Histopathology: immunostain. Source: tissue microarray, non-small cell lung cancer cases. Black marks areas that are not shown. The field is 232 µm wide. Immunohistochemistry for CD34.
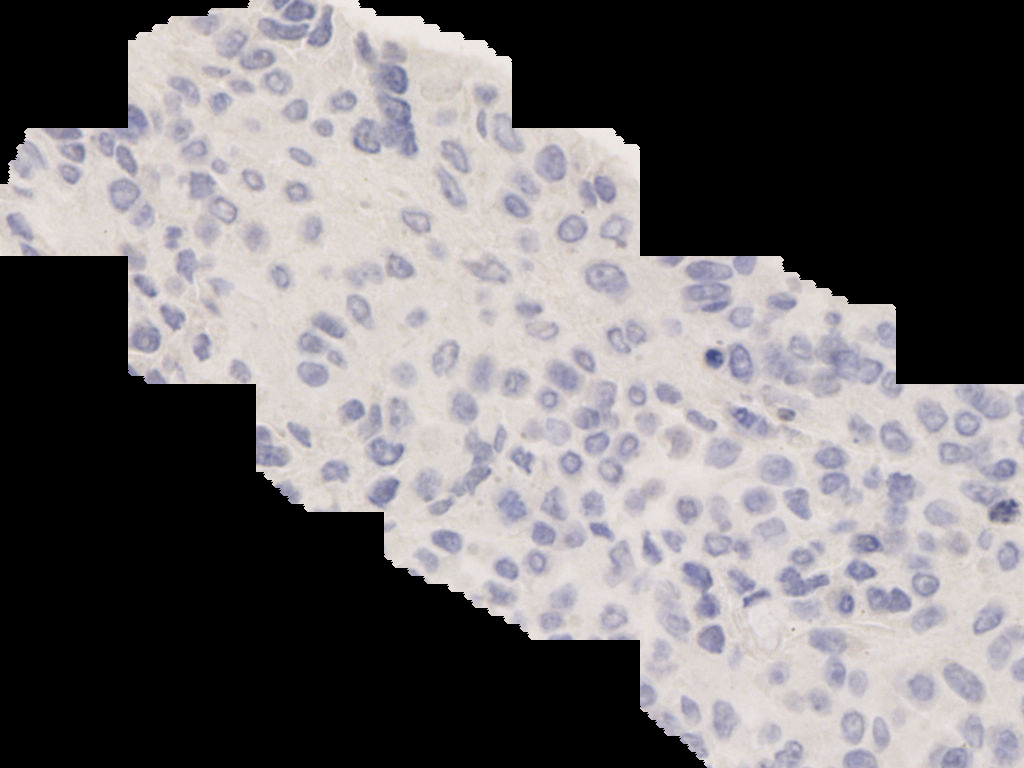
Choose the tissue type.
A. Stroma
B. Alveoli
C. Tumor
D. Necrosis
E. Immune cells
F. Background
C. Tumor